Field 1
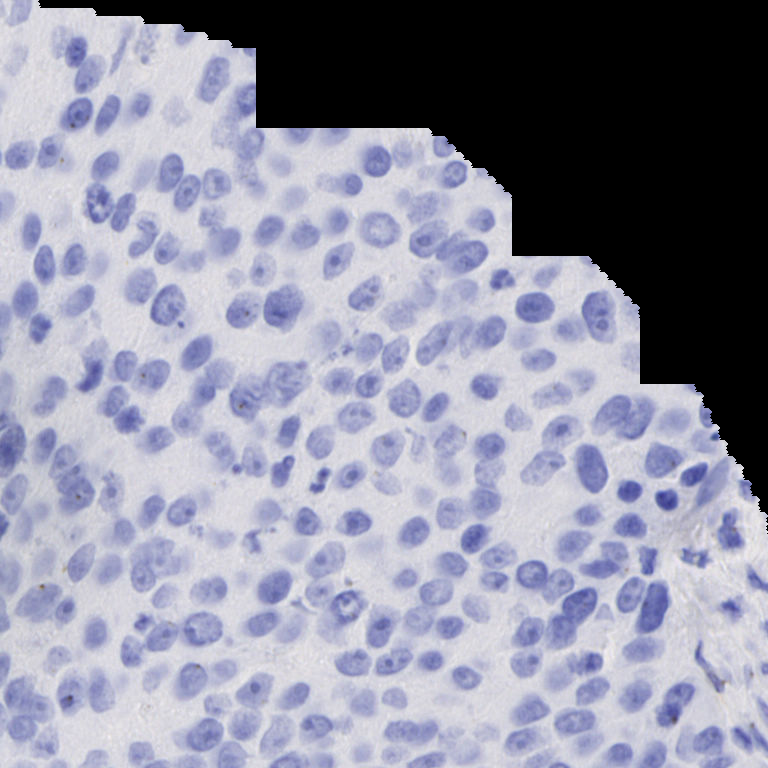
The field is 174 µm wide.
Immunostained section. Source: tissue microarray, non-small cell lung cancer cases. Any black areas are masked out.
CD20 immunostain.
The field consists mainly of tumor tissue.
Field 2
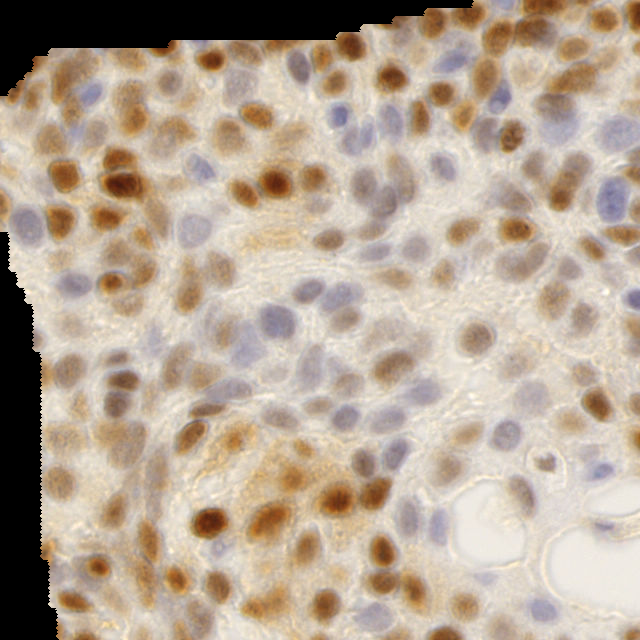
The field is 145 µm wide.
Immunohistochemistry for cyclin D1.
Tumor tissue.
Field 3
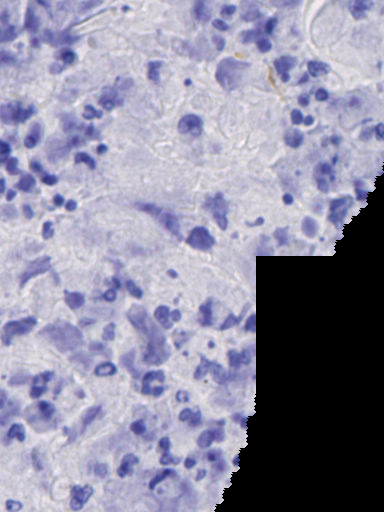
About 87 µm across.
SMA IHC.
Necrosis.